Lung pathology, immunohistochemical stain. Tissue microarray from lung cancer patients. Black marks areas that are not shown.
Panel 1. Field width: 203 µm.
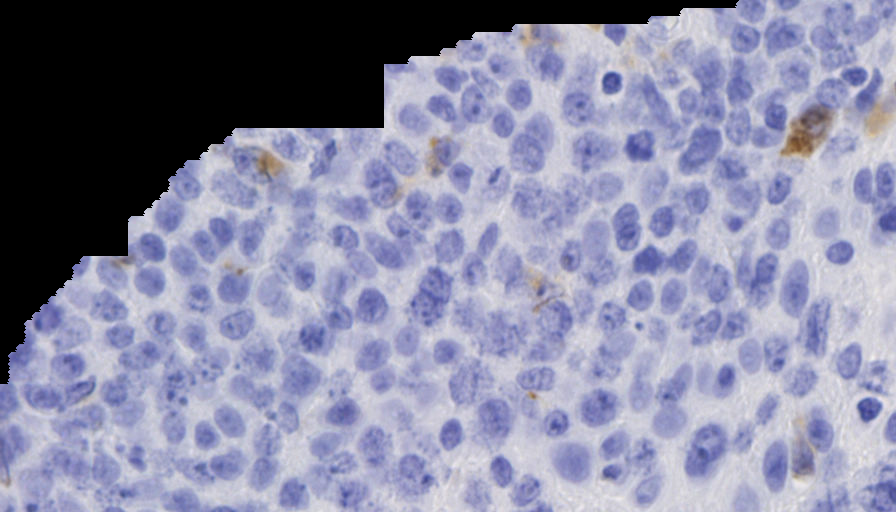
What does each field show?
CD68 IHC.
Tumor tissue.
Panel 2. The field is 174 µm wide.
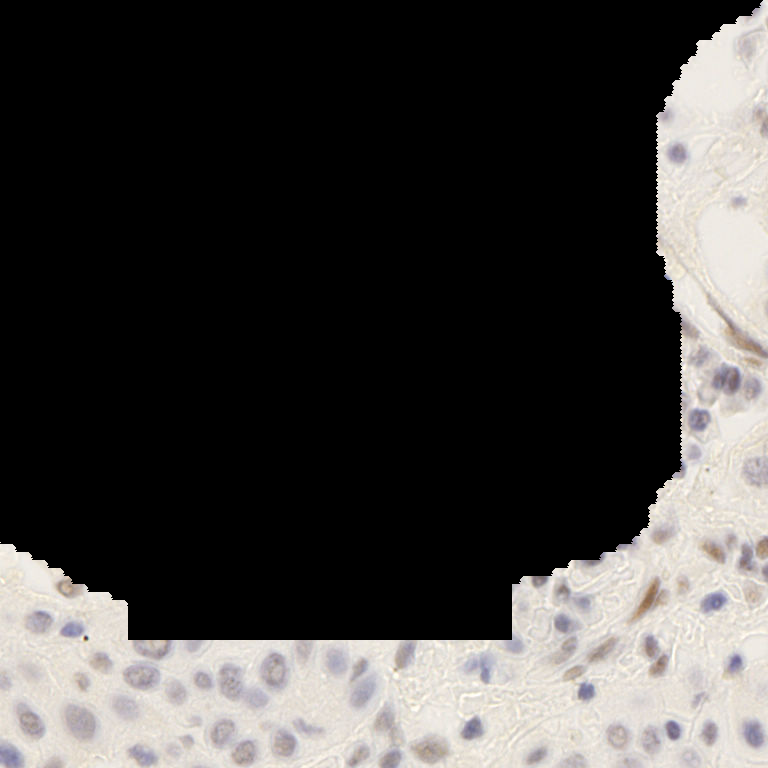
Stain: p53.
Tumor tissue.
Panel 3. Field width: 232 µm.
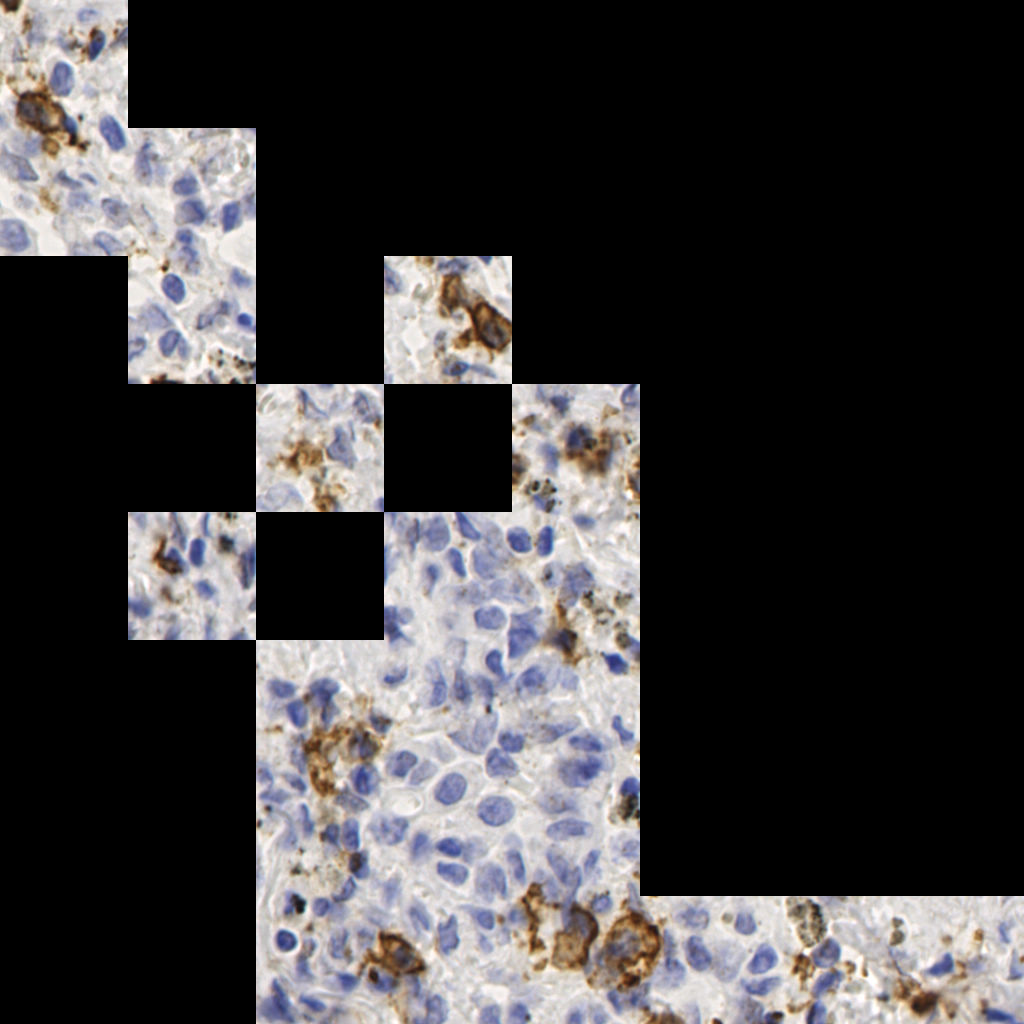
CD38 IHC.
Alveolar tissue.